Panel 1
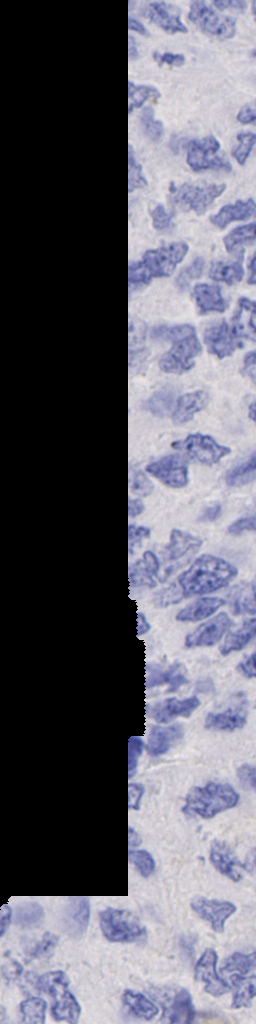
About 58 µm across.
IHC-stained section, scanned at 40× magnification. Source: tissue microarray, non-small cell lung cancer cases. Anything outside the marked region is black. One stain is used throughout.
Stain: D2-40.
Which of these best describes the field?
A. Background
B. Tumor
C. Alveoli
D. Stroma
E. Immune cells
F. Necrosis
B. Tumor
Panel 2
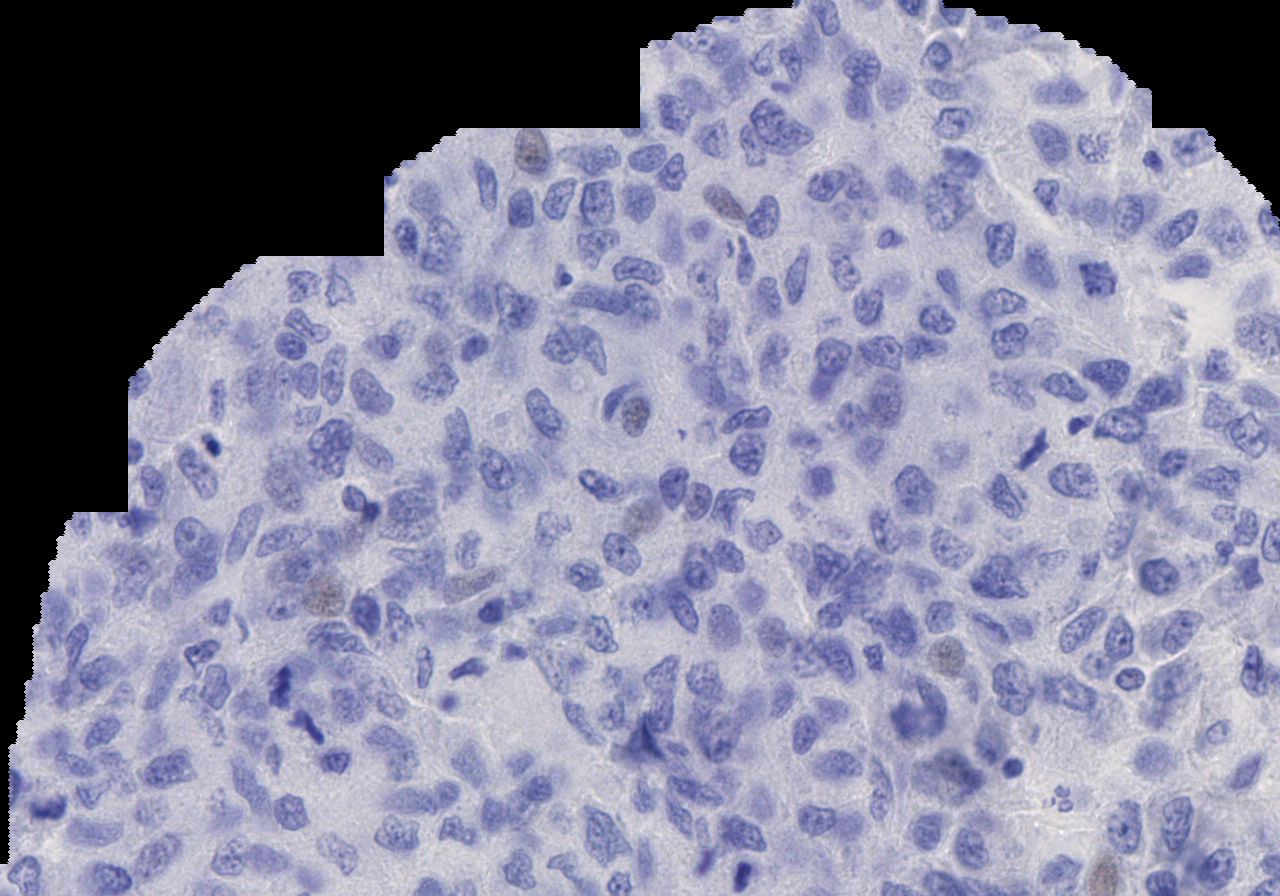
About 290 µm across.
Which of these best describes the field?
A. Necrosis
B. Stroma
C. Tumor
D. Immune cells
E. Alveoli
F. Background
C. Tumor